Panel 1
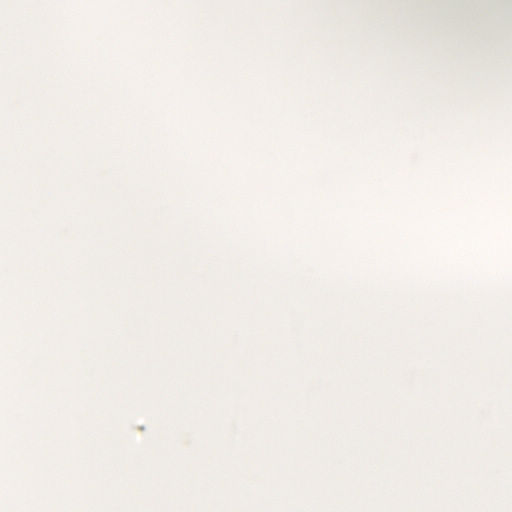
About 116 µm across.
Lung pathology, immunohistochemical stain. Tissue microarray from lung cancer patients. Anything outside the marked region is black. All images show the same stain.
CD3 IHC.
Background.
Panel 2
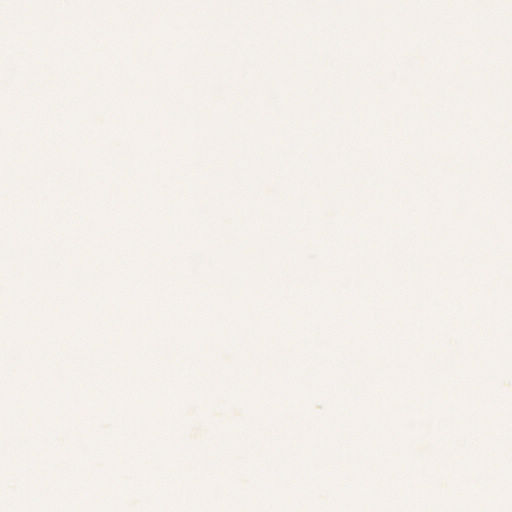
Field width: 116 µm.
Tissue type: background.